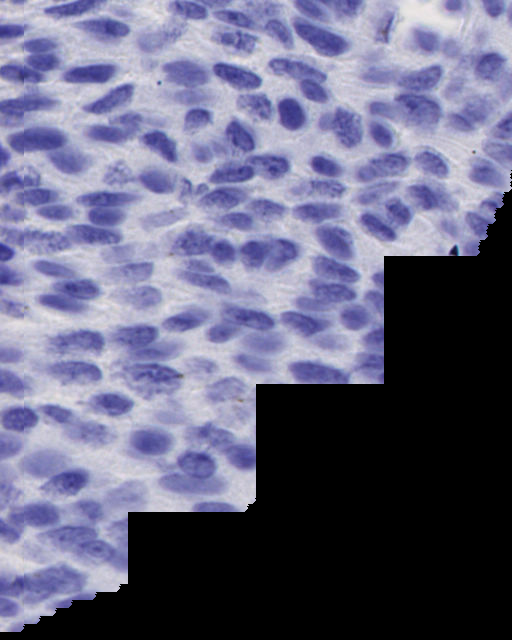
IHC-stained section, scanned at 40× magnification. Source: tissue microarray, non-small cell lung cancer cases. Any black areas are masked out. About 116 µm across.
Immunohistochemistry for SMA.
The field consists mainly of tumor.